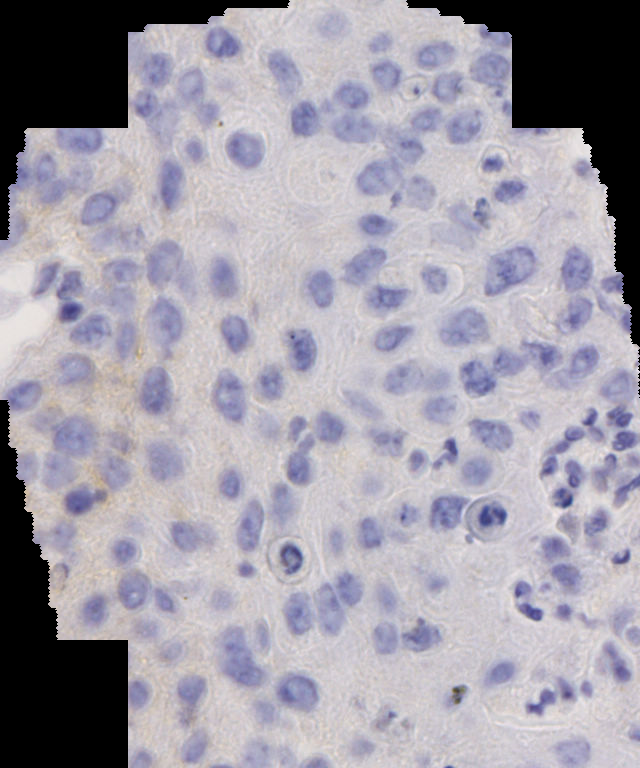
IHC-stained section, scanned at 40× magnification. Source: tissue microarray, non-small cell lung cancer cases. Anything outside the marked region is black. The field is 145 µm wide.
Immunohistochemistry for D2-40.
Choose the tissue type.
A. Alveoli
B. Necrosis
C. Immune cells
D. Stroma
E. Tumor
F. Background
E. Tumor